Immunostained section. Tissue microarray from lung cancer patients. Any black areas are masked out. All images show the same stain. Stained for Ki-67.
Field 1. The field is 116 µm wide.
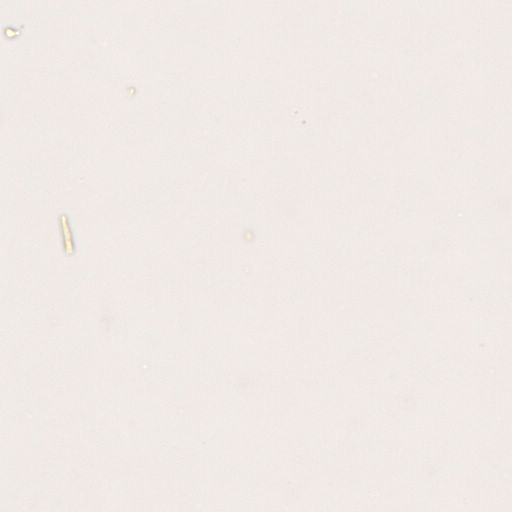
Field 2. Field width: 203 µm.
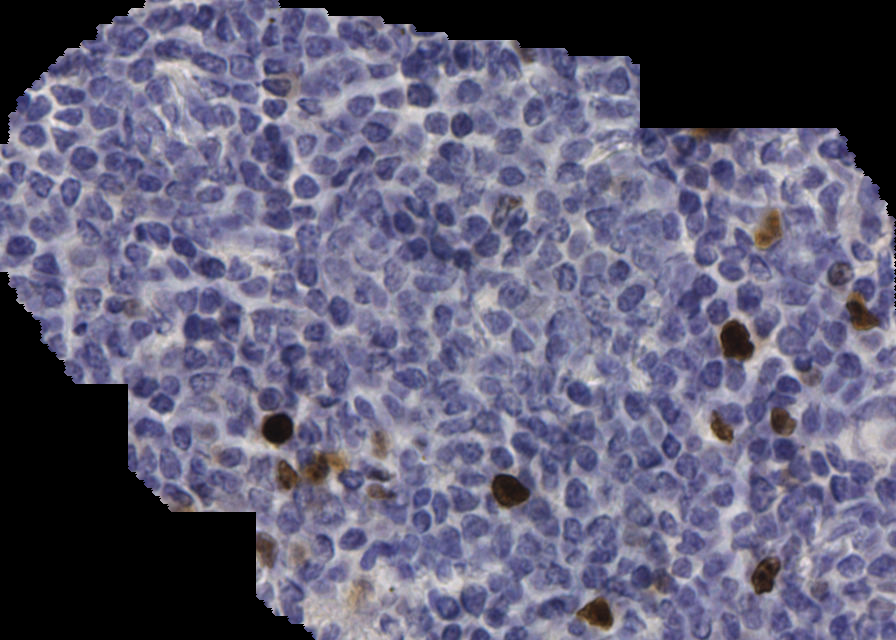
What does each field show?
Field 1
Background.
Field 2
Immune cells.